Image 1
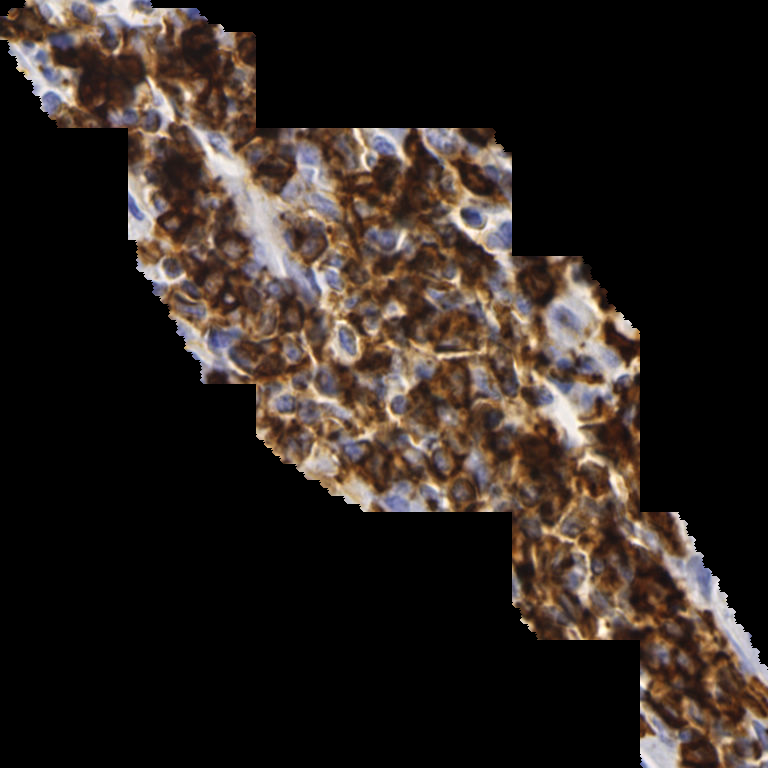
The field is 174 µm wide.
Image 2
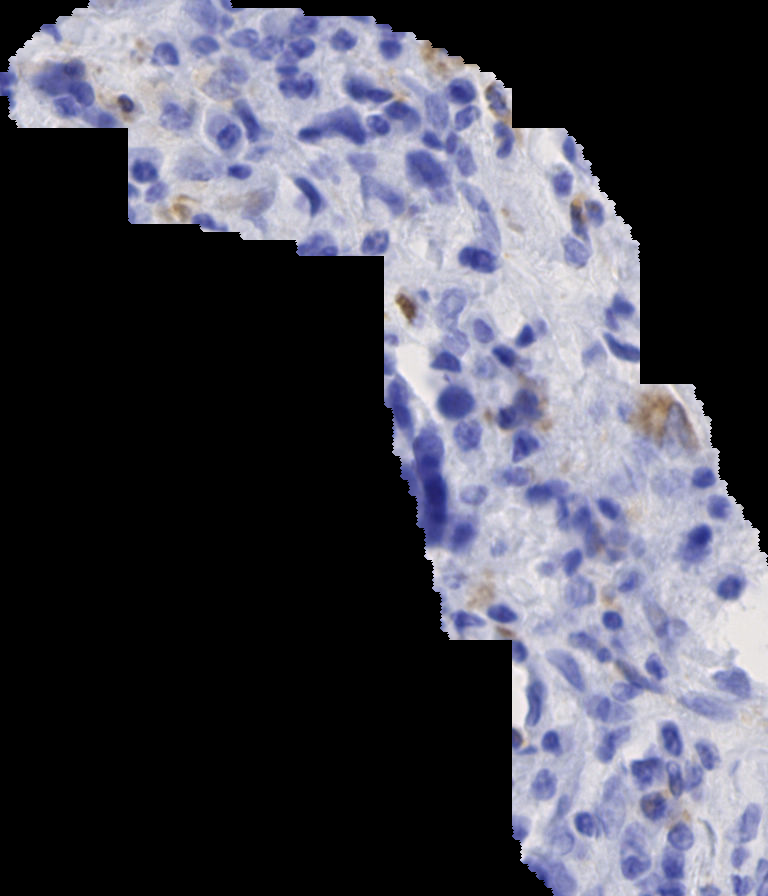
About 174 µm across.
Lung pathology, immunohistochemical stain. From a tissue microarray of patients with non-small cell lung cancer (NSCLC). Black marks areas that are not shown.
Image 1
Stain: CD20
Tissue: immune cells
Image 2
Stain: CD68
Tissue: stroma